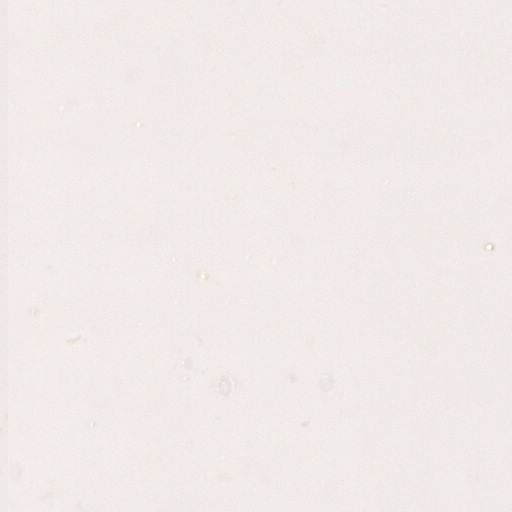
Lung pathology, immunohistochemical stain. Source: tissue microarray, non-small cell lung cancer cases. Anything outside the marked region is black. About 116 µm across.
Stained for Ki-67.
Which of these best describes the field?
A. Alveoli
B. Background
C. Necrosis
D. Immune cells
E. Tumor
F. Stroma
B. Background